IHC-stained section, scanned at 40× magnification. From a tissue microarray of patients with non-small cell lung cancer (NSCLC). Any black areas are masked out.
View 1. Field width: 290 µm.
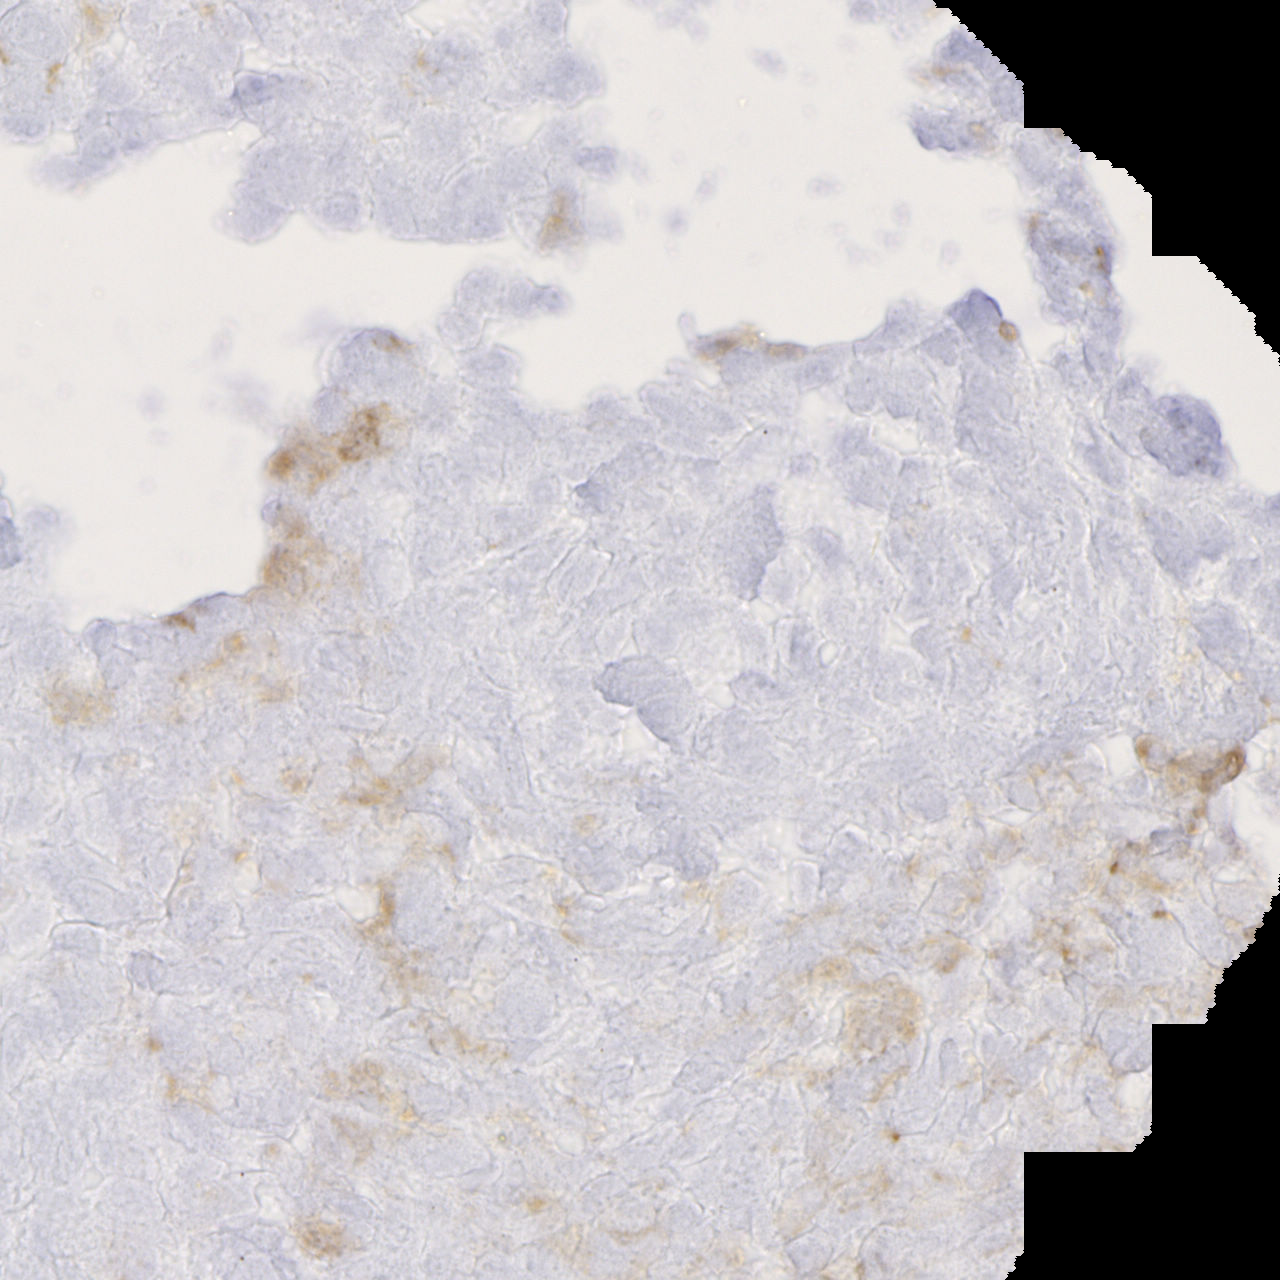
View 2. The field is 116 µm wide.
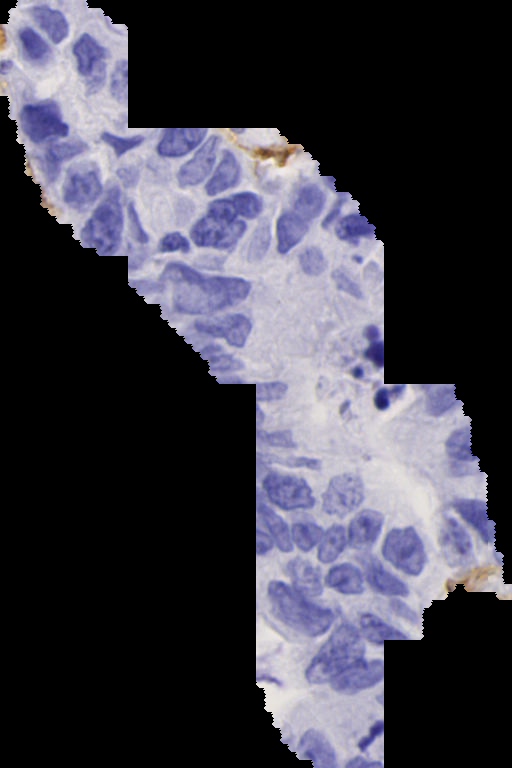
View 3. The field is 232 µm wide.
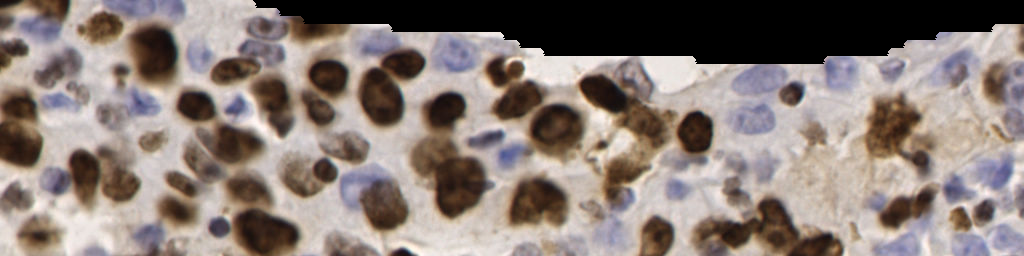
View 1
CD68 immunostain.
Predominantly necrotic tissue.
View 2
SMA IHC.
Predominantly tumor cells.
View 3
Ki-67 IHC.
The field consists mainly of tumor cells.